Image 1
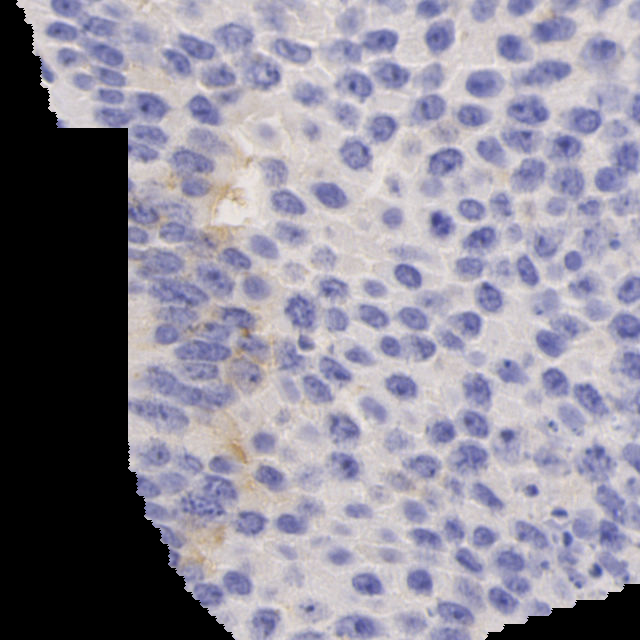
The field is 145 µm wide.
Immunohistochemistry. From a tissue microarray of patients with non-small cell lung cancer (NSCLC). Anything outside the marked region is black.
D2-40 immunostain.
This field shows tumor cells.
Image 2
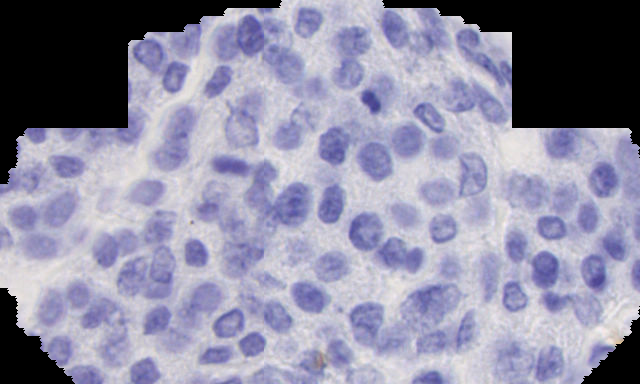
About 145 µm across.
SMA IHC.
The field consists mainly of tumor cells.
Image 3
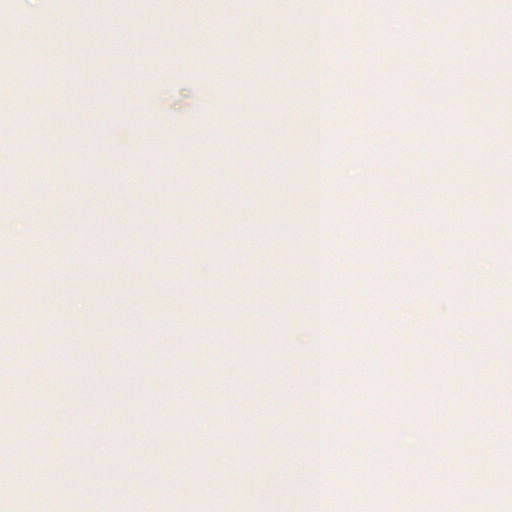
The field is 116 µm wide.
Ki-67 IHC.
Labeled "background".
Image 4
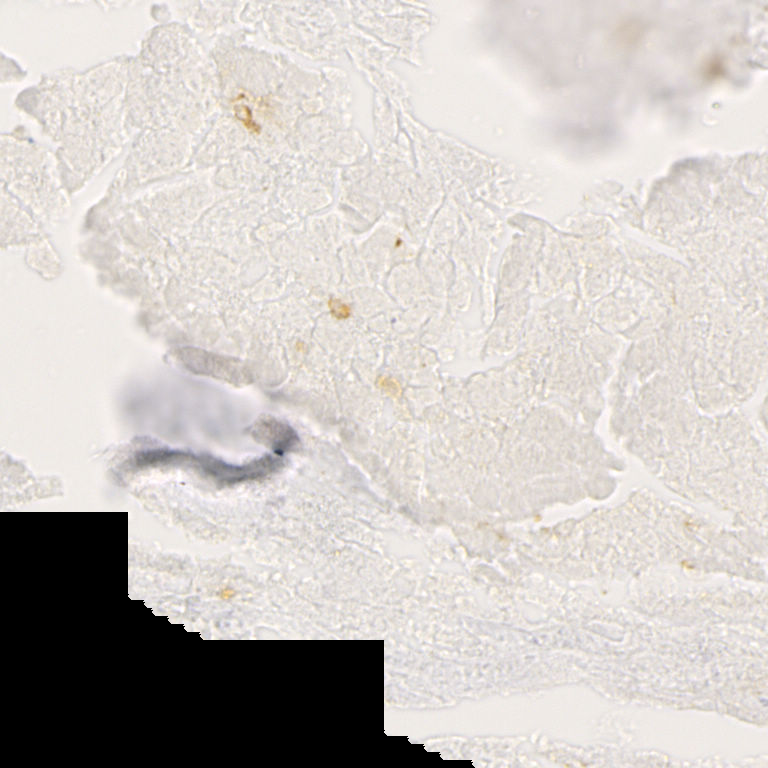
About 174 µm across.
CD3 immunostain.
This field shows necrosis.